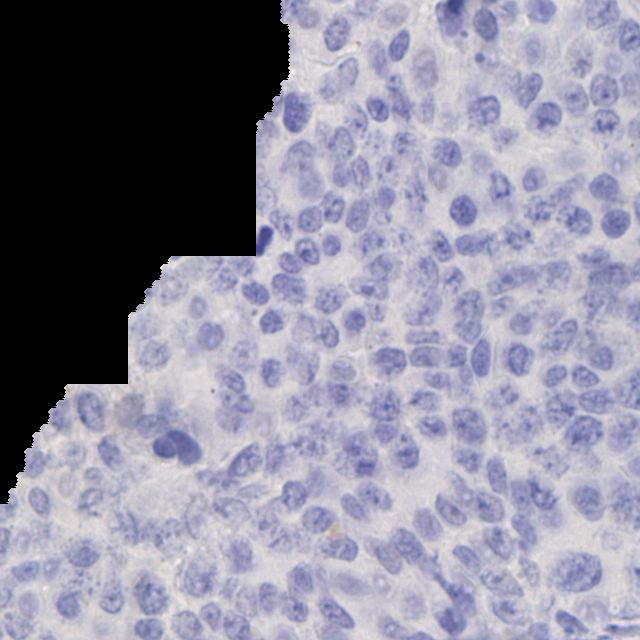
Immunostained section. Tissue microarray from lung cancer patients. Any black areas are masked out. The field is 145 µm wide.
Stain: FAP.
Tissue type: tumor cells.